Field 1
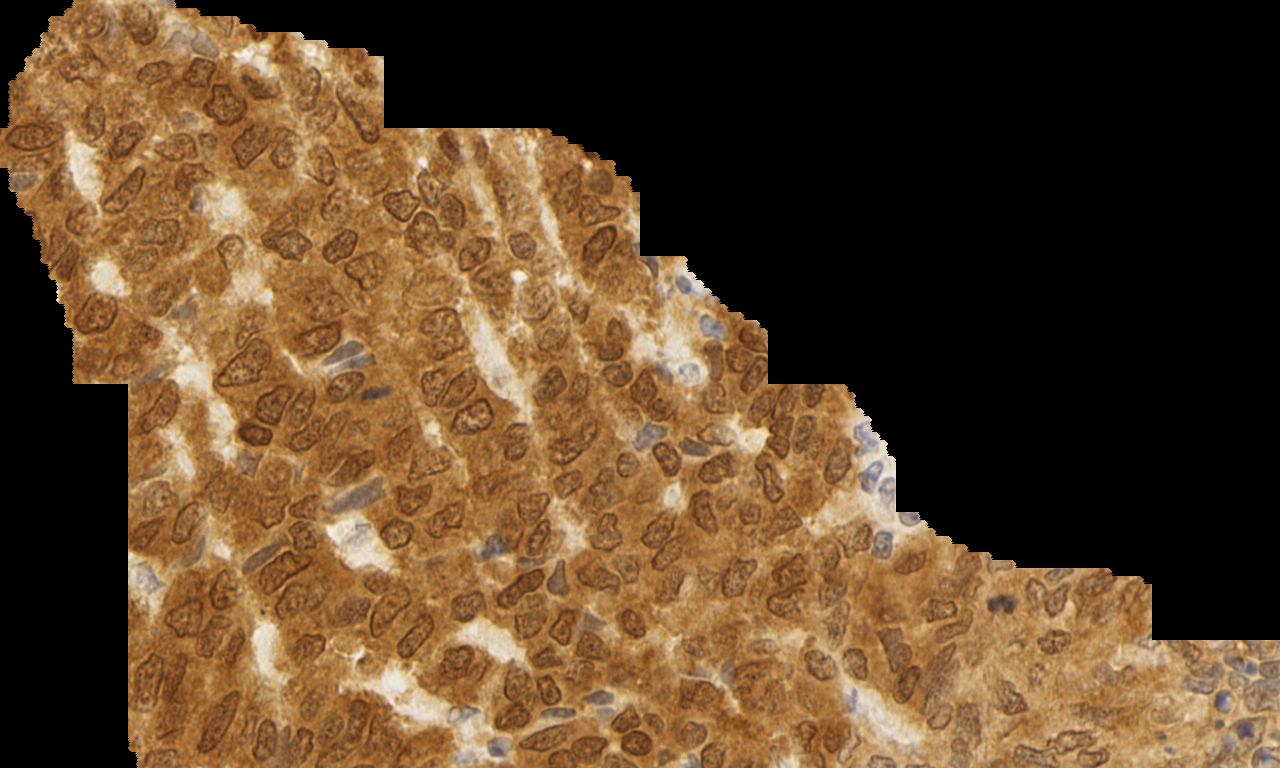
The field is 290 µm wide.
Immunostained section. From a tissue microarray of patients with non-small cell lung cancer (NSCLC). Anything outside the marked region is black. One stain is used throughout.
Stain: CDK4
Tissue: tumor
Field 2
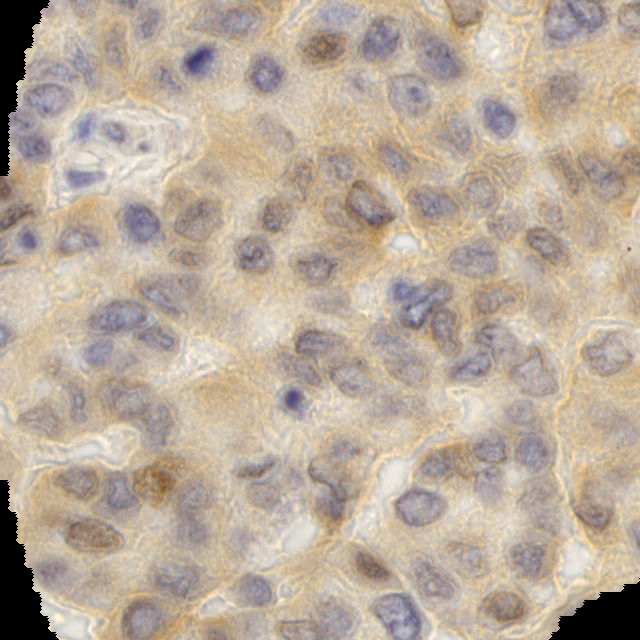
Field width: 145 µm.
Tissue: tumor
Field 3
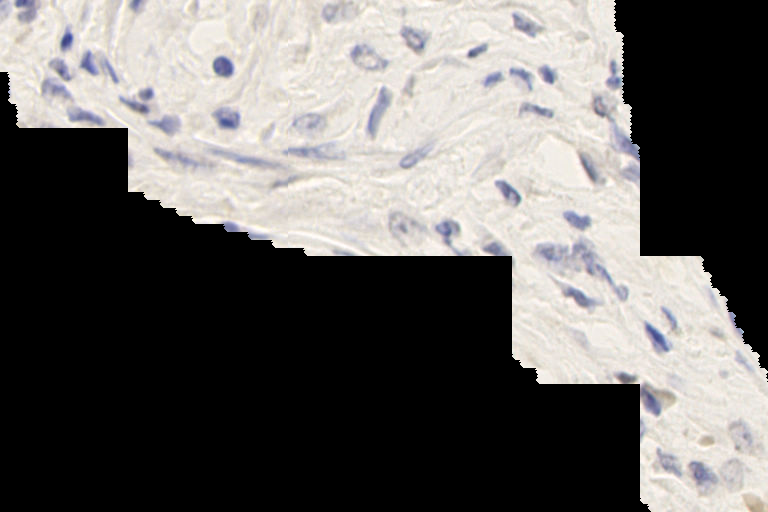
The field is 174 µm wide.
Tissue: stroma
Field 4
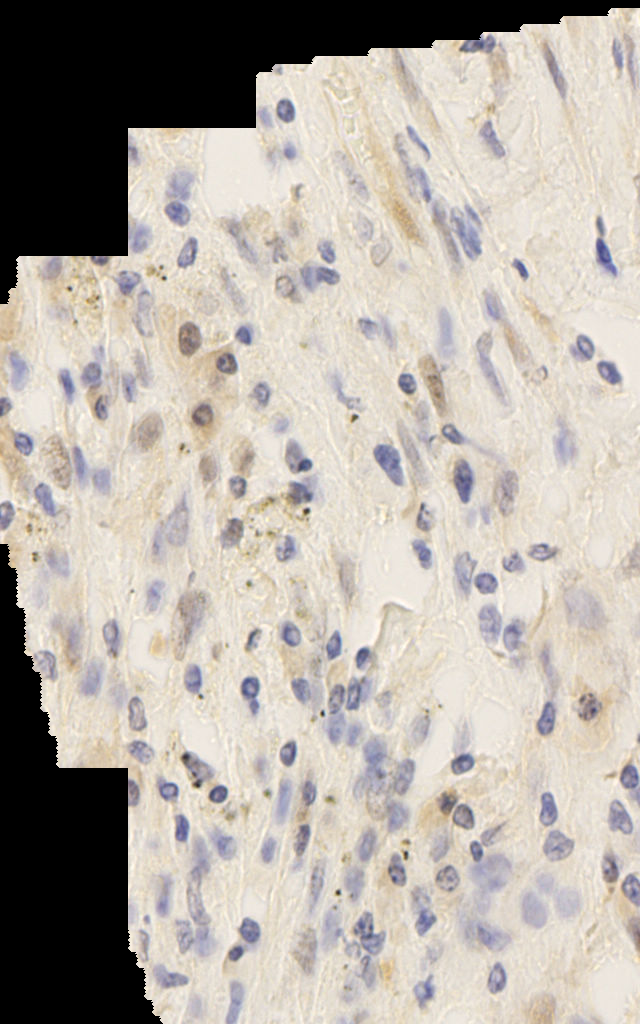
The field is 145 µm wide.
Tissue: stroma